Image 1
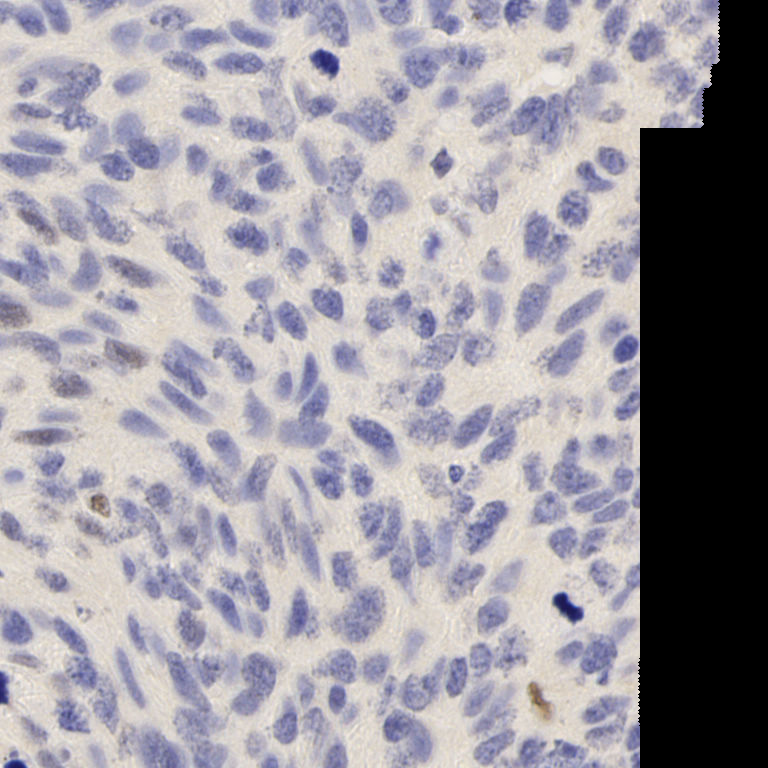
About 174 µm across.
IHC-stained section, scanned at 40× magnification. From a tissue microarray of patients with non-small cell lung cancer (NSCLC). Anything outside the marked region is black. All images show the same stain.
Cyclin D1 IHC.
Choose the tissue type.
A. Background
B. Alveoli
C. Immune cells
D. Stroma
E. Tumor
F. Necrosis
E. Tumor
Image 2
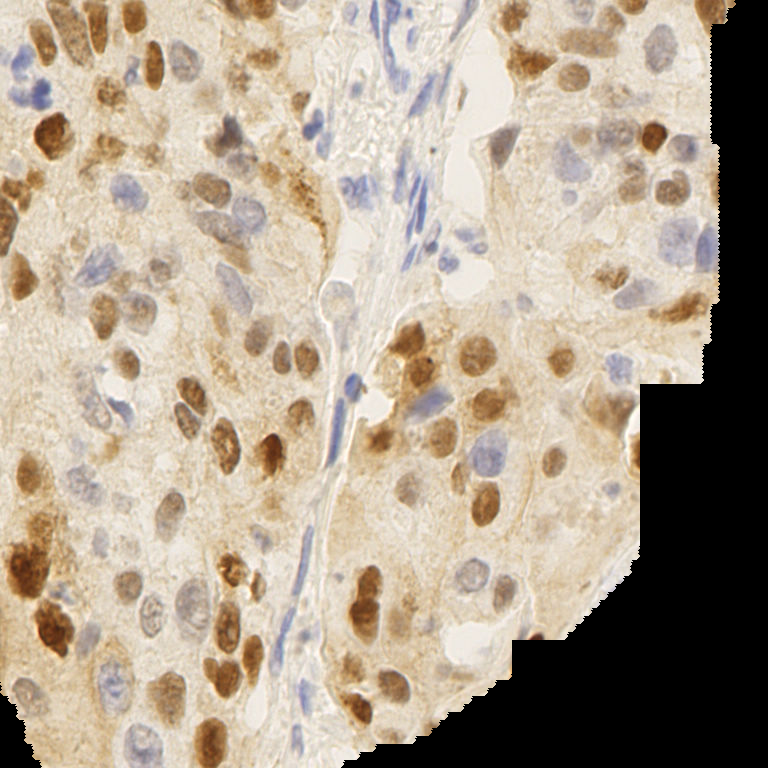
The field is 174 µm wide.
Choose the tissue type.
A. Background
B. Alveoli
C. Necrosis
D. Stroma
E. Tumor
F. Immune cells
E. Tumor